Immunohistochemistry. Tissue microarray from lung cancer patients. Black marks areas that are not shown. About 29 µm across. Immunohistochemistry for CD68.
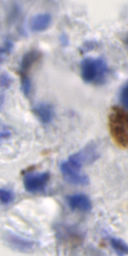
Tissue type: alveoli.